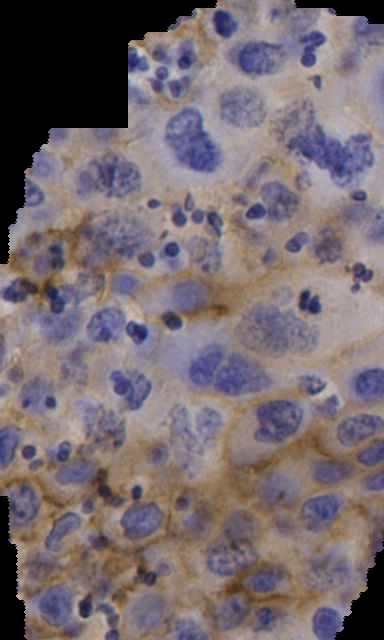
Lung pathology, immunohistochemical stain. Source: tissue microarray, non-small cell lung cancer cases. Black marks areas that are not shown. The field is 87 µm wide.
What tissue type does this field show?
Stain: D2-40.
Tumor cells.